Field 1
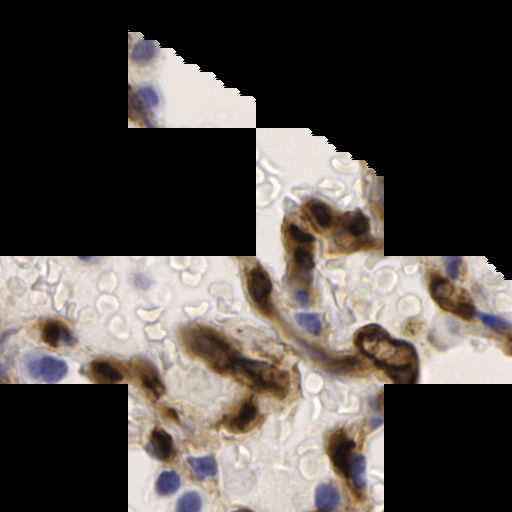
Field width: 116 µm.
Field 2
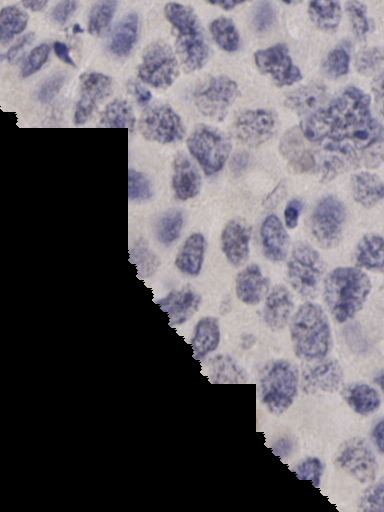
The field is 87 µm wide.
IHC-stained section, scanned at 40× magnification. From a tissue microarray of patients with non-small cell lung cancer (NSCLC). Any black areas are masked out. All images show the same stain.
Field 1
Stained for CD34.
This field shows alveolar tissue.
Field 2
This field shows tumor.